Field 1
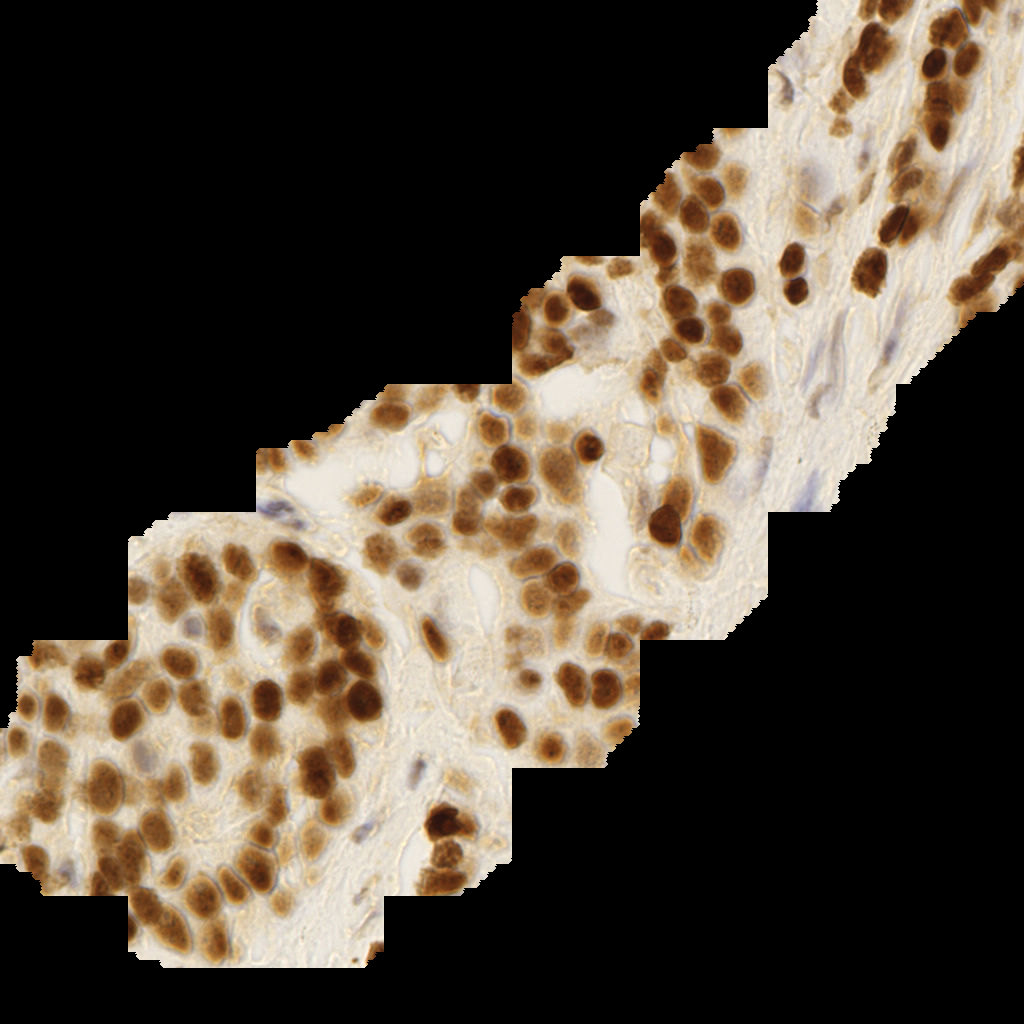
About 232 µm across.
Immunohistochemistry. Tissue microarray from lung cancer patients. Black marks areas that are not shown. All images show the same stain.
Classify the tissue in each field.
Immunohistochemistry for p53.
Tumor tissue.
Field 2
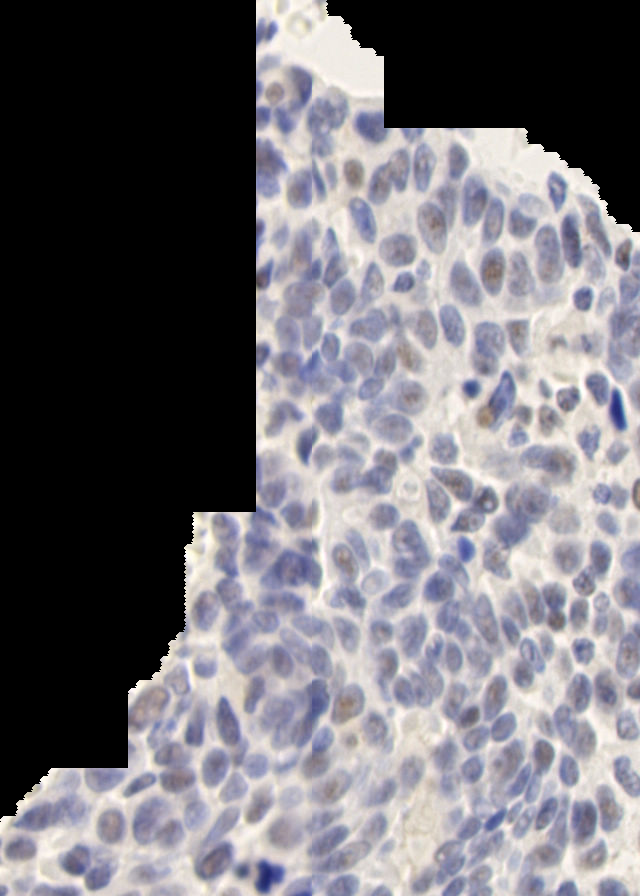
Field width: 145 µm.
Tumor tissue.
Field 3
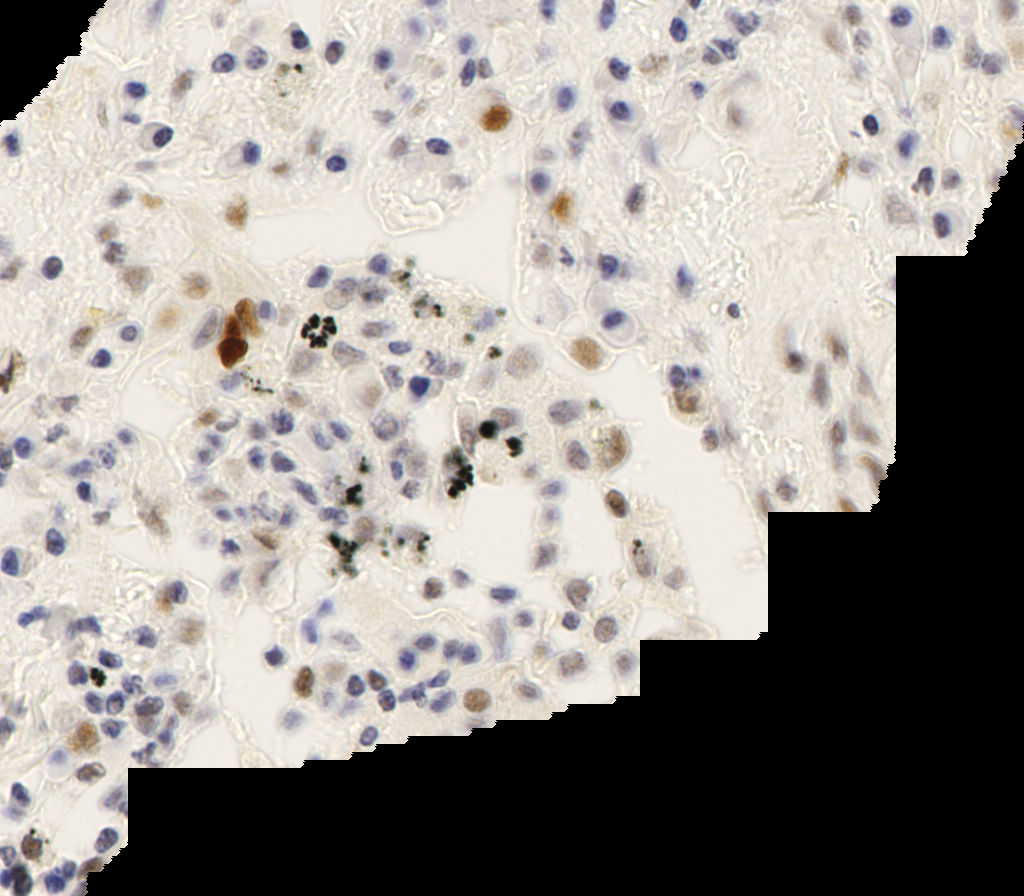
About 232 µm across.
Stromal tissue.